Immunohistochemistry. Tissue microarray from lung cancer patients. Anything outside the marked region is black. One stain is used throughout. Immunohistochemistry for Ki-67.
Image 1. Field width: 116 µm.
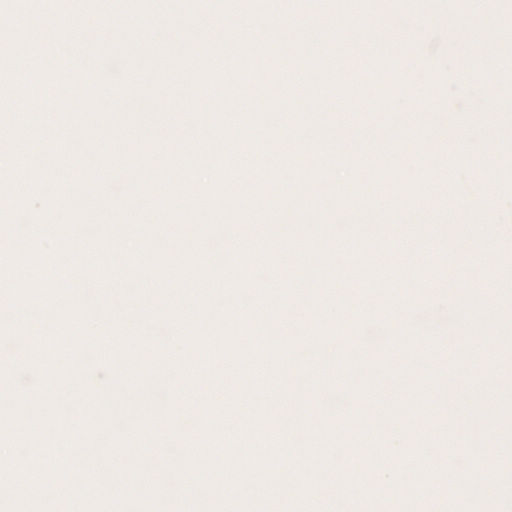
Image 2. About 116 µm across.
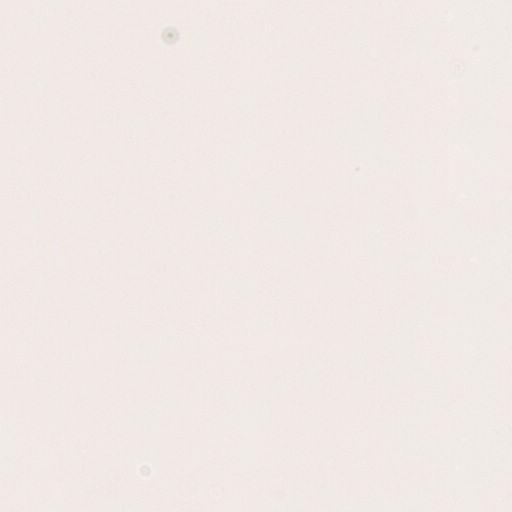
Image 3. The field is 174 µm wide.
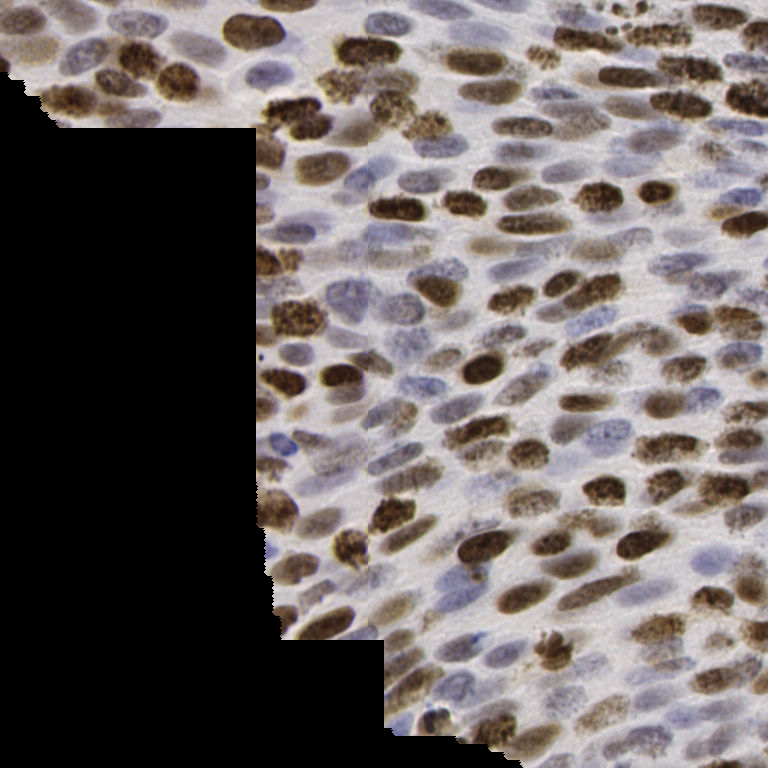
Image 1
Tissue type: background.
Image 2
Background.
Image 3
Tissue type: tumor tissue.